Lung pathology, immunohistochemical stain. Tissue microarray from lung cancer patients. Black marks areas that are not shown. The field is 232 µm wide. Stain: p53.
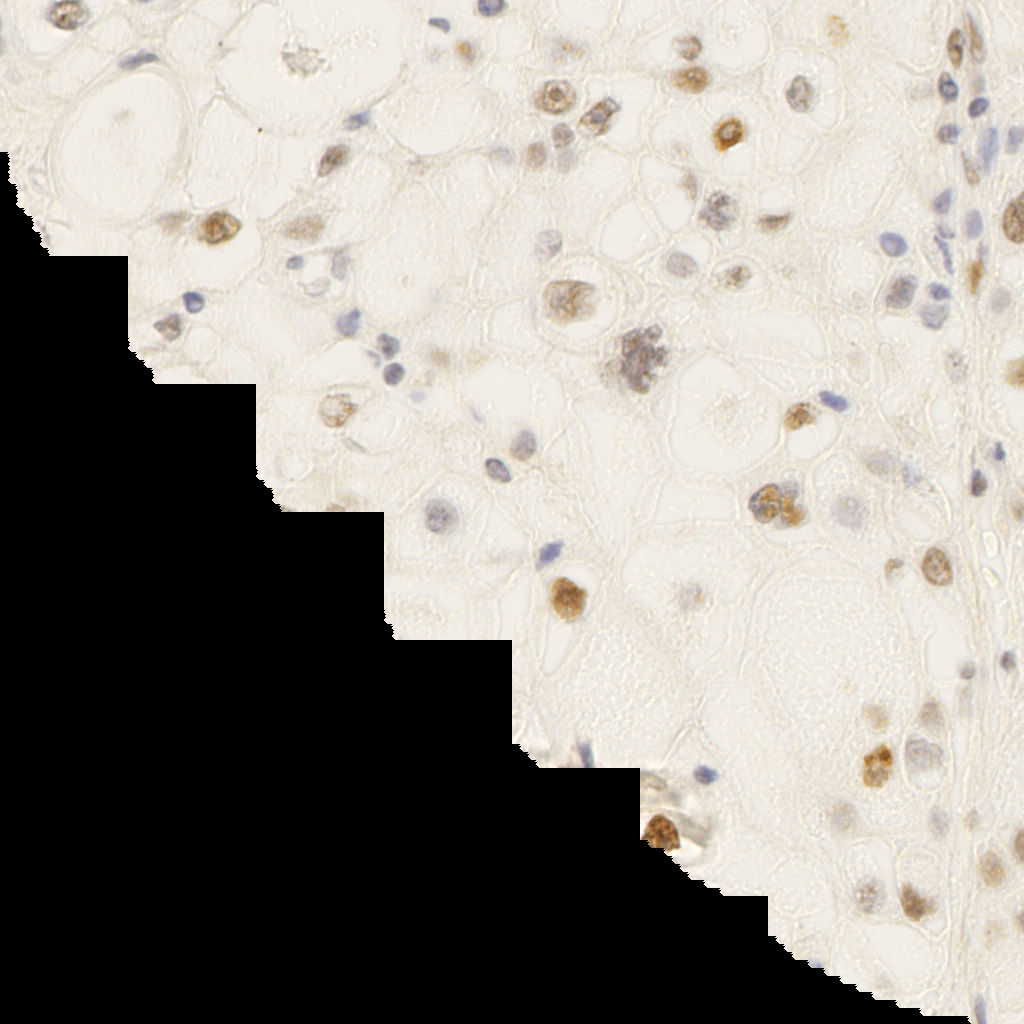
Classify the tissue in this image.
Tumor cells.